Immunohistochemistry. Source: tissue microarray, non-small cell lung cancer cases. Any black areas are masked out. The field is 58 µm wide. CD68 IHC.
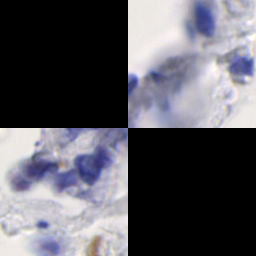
The region was marked as alveoli.